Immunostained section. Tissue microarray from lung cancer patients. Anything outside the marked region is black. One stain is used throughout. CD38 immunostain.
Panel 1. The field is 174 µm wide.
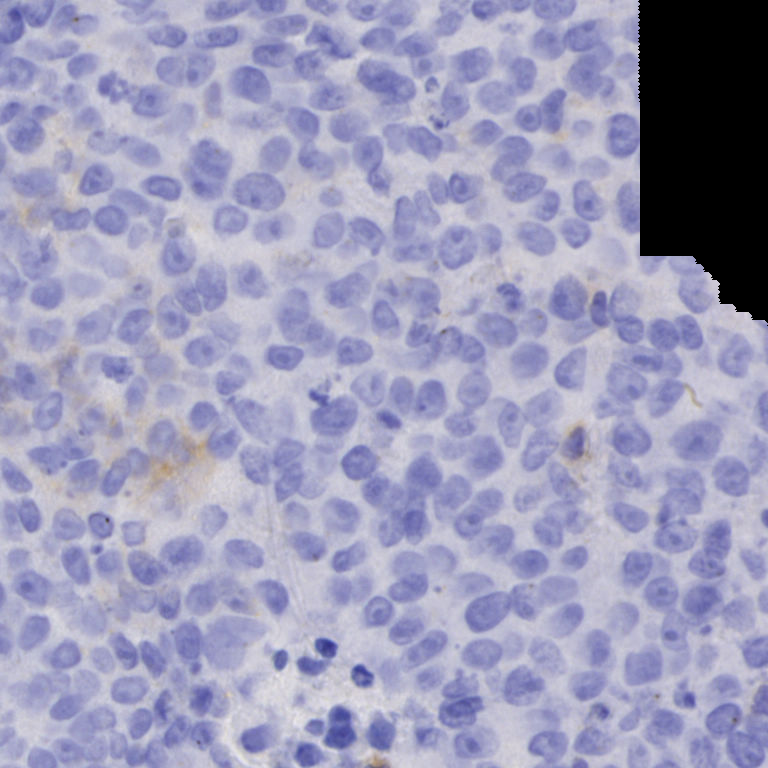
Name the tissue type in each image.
Tumor tissue.
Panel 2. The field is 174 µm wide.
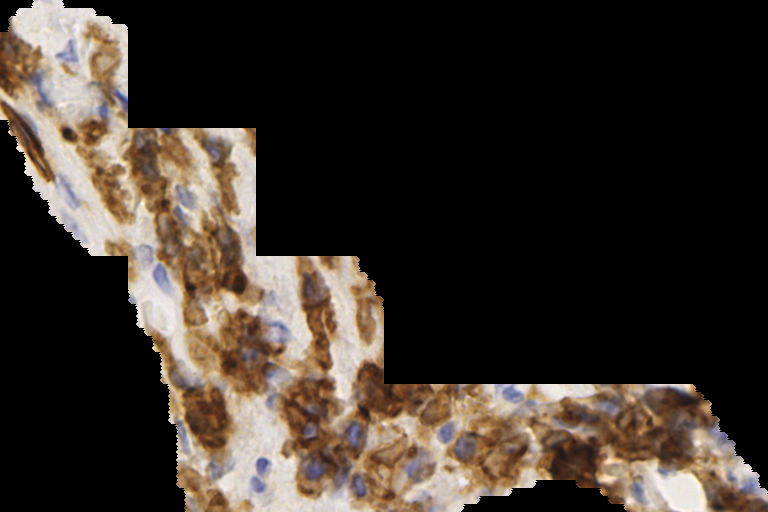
Immune cells.
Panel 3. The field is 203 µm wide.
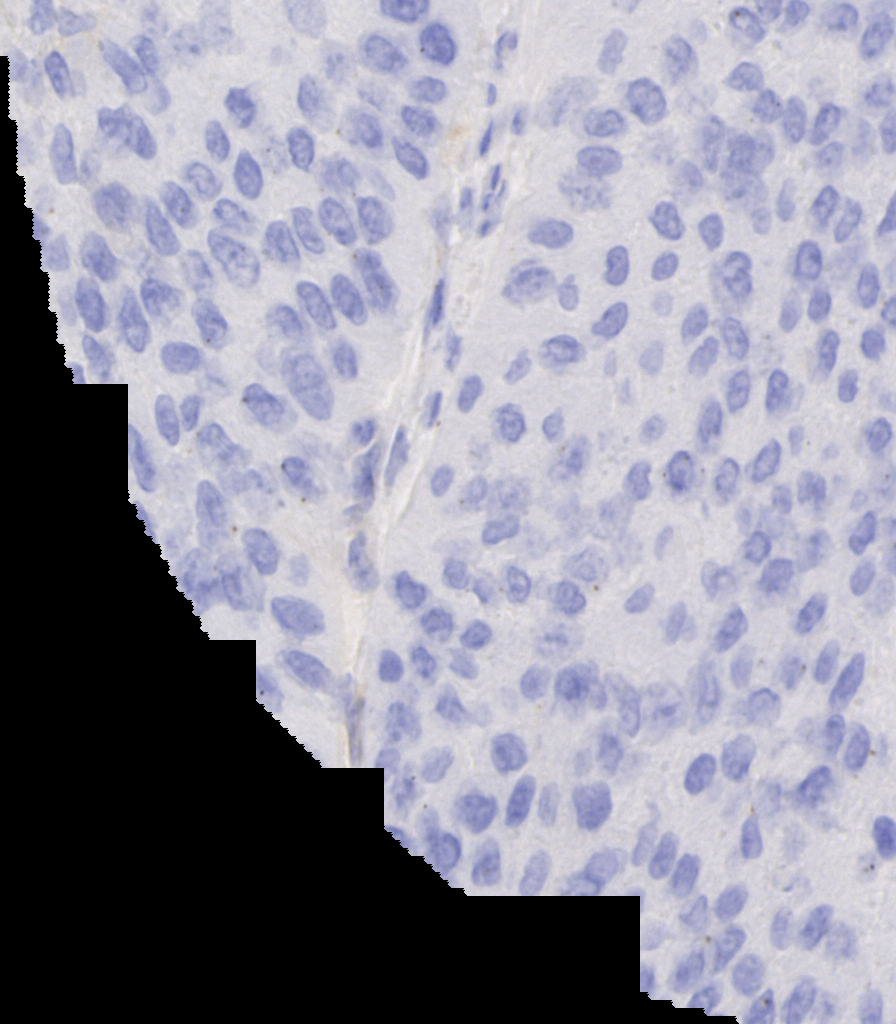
Tumor tissue.